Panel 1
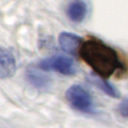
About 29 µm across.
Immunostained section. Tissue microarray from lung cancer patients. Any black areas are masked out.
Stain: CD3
Tissue: alveoli
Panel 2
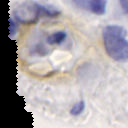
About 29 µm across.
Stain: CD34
Tissue: alveoli
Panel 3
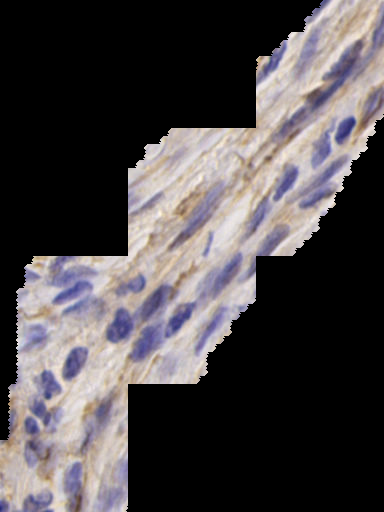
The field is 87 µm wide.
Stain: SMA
Tissue: stroma